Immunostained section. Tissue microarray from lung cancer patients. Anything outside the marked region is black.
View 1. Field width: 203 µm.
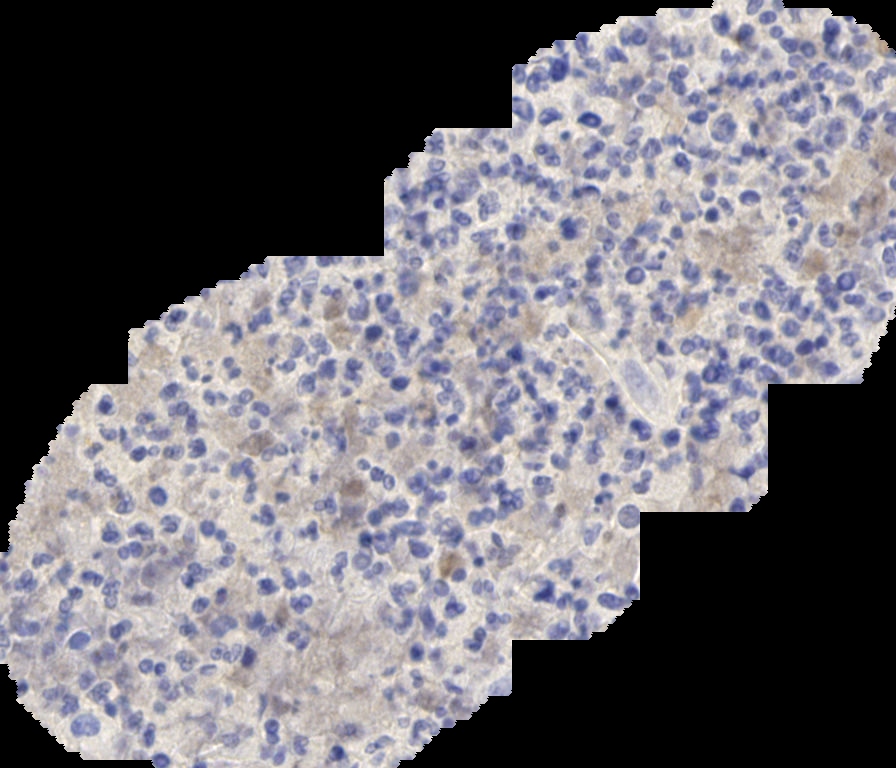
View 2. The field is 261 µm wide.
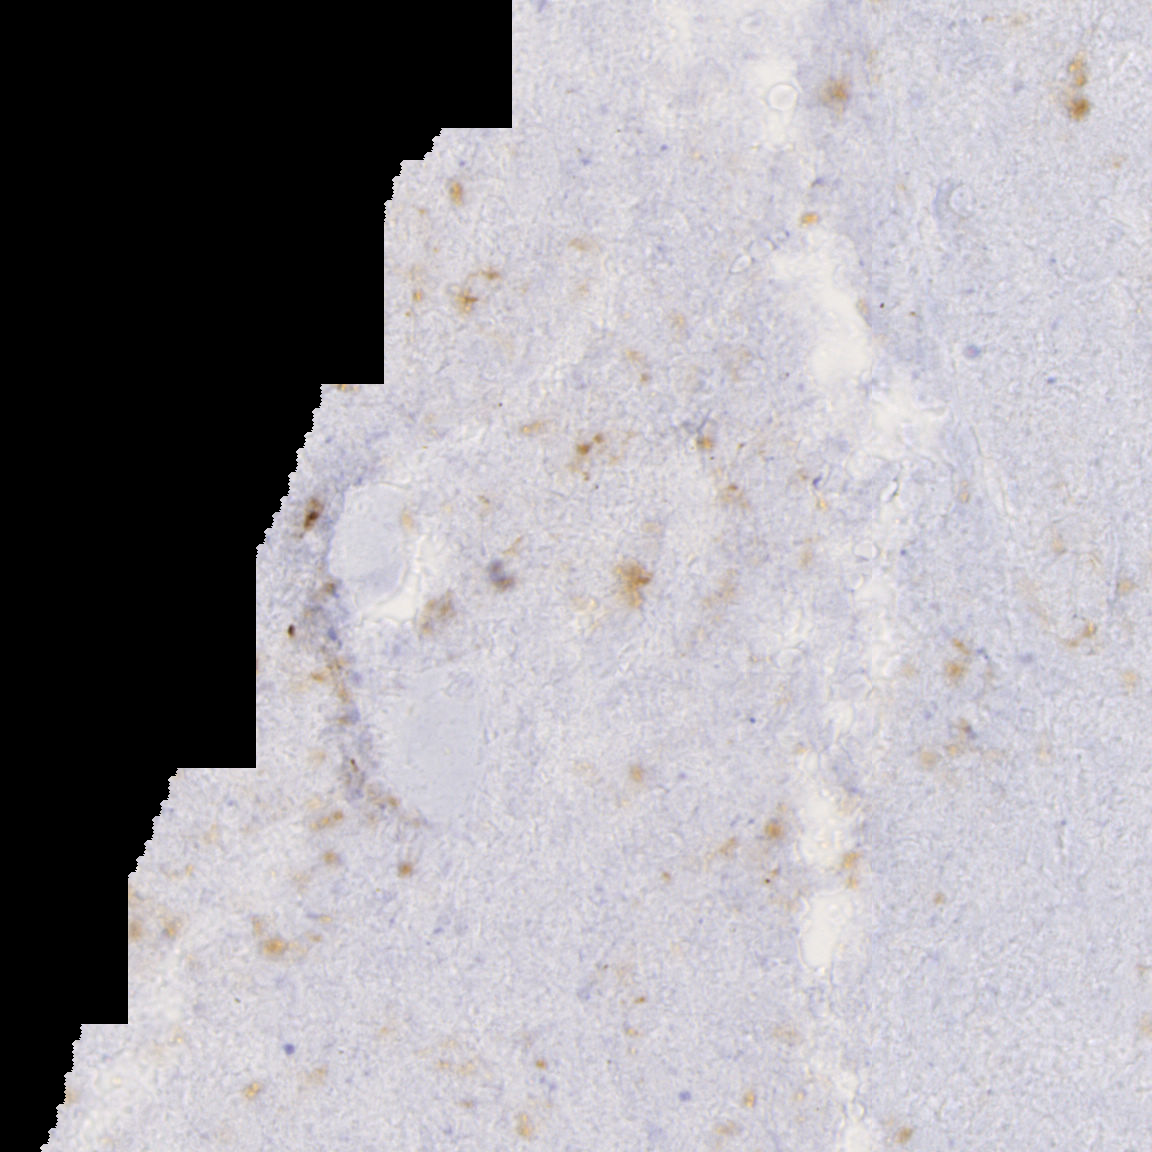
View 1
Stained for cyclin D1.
This field shows immune cells.
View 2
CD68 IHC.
This field shows necrotic tissue.